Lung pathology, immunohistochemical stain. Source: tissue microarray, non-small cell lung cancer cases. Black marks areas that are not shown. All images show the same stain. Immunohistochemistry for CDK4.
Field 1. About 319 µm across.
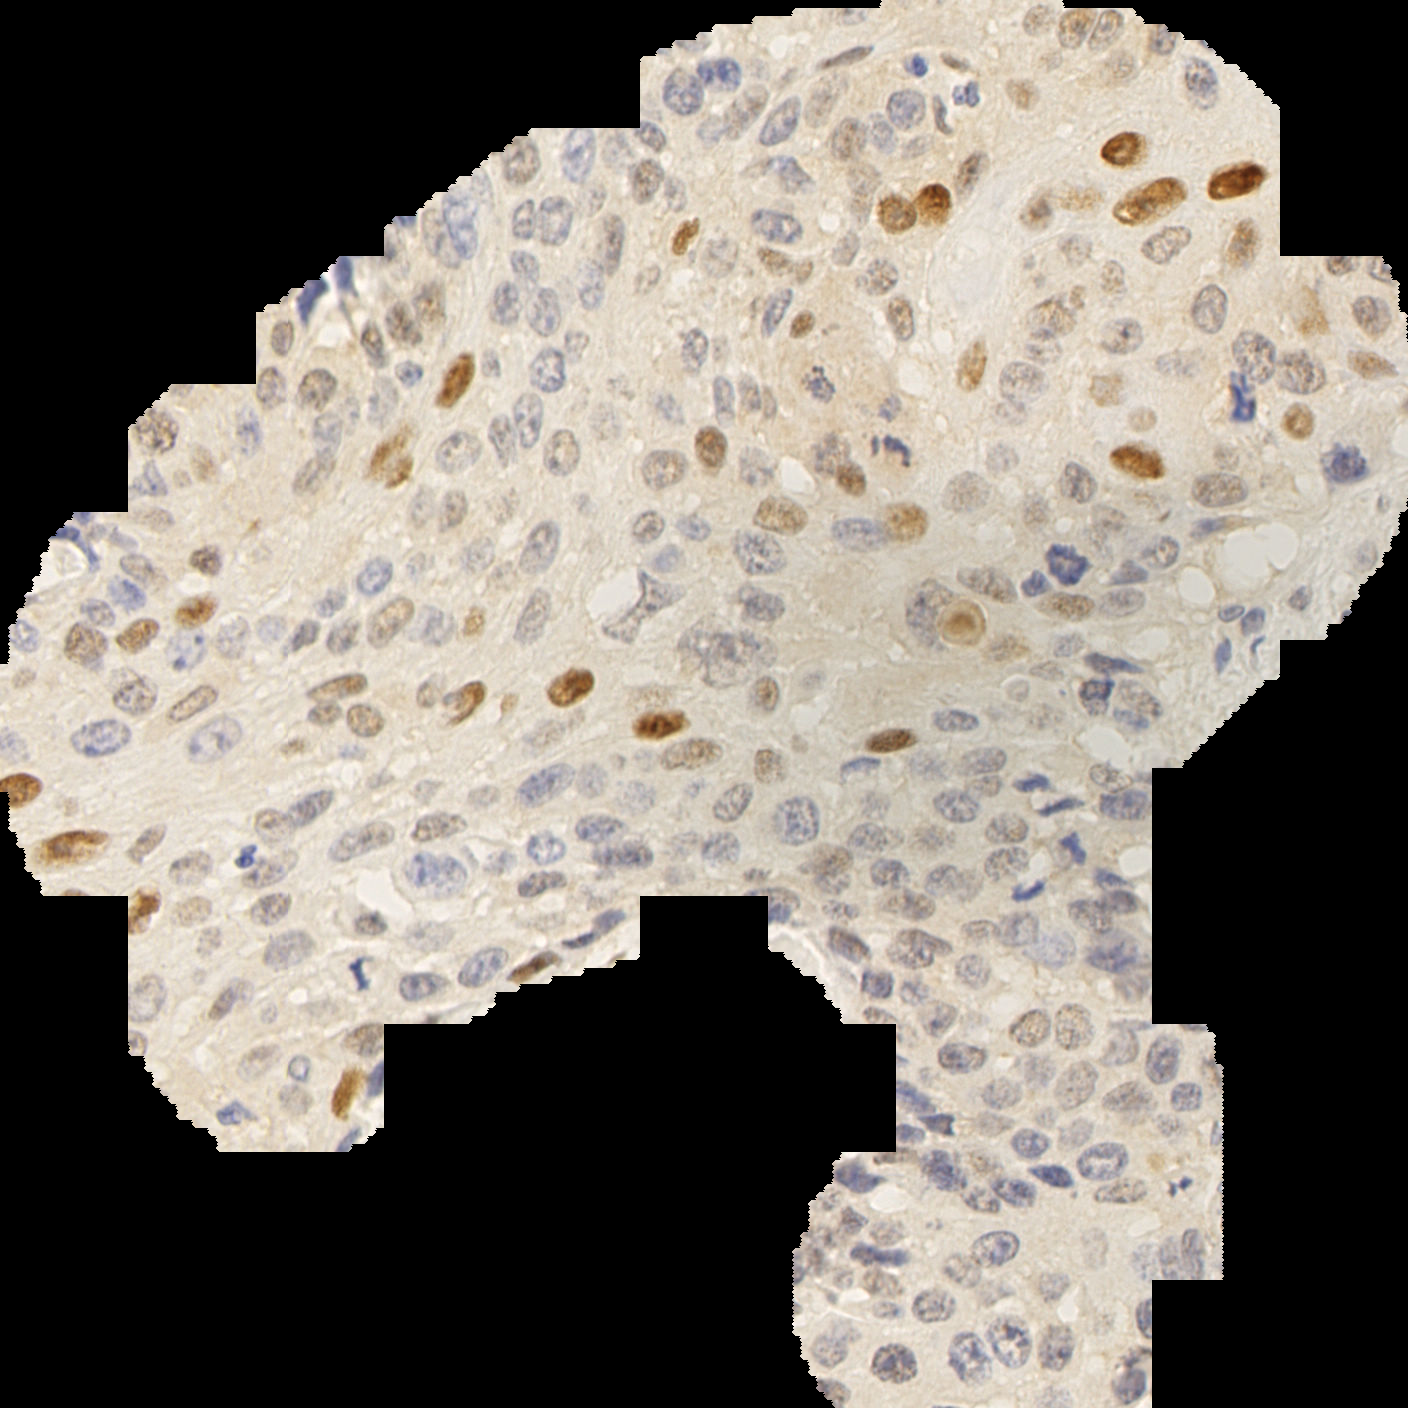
This field shows tumor tissue.
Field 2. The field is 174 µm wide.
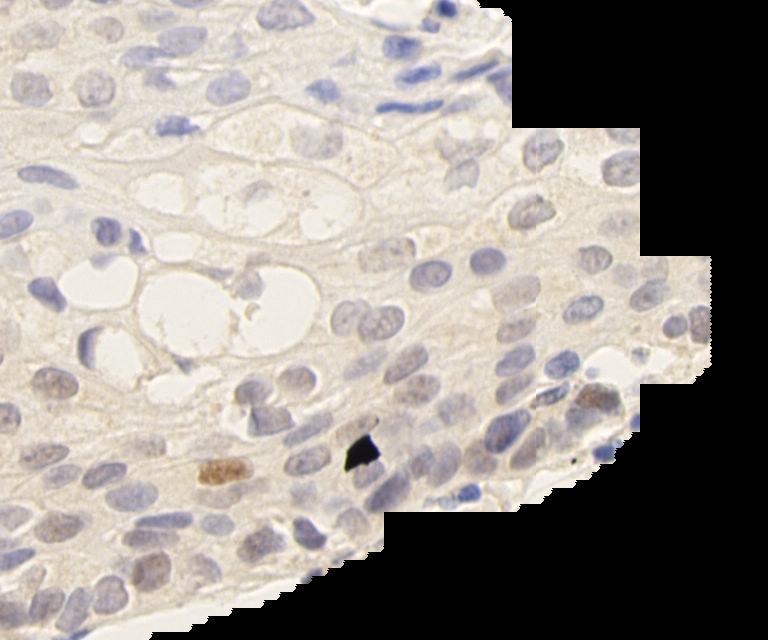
Predominantly tumor tissue.